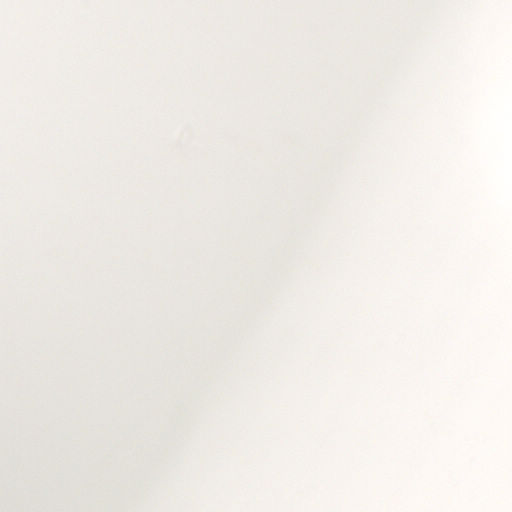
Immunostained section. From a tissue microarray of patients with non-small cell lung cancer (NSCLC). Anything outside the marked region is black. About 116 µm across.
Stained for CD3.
Labeled "background".